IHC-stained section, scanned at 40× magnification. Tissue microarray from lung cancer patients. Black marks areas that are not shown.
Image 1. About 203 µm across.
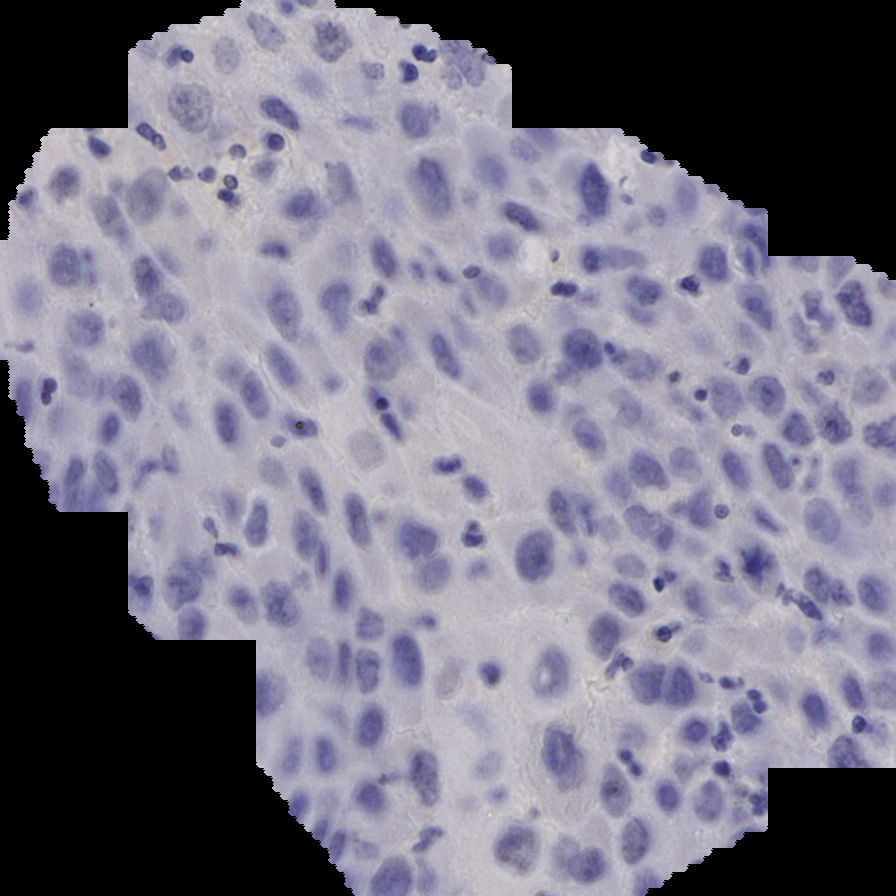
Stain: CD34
Tissue: tumor
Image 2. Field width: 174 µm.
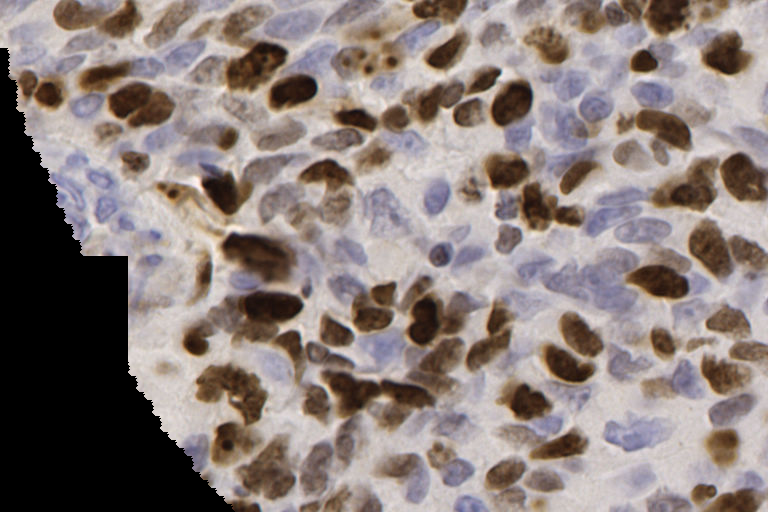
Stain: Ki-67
Tissue: tumor
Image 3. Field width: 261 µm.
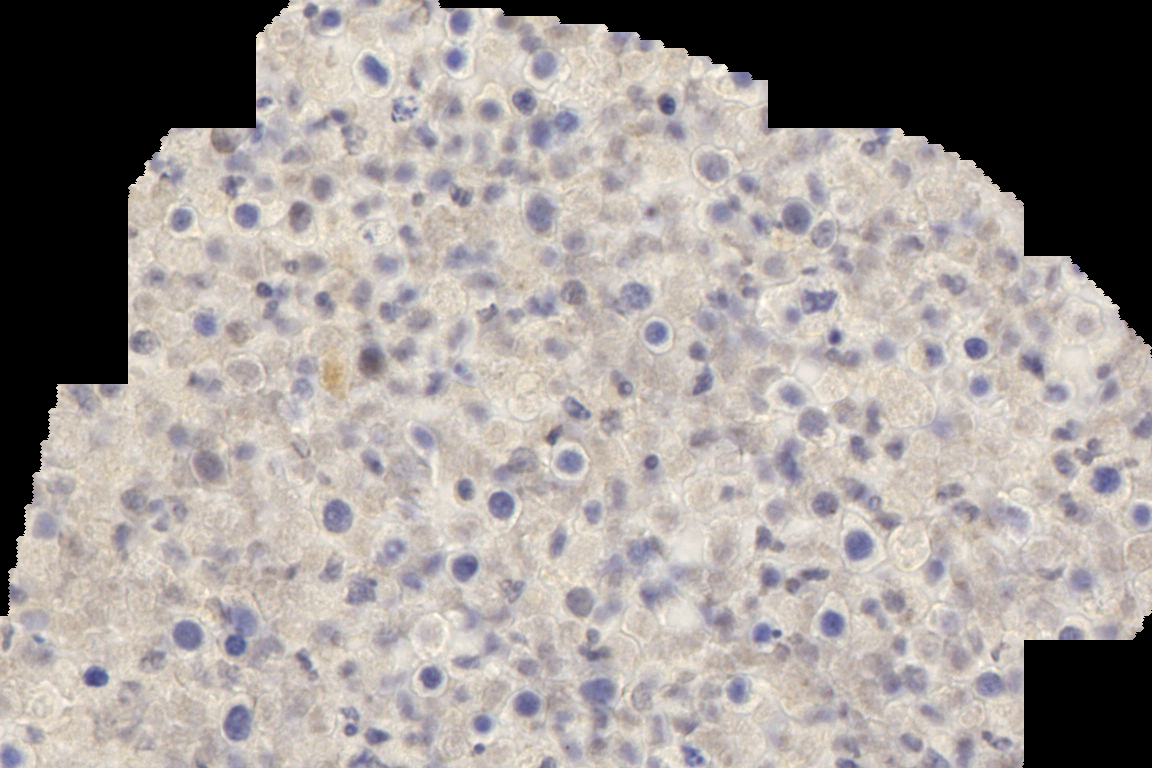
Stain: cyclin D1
Tissue: necrosis